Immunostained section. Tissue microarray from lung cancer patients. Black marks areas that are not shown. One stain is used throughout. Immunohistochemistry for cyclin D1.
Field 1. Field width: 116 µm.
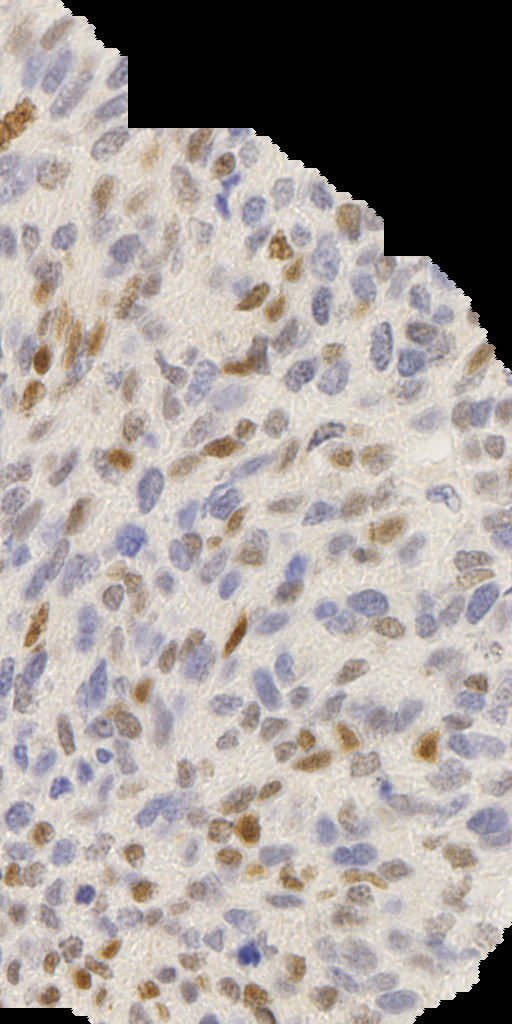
Tissue type: tumor cells.
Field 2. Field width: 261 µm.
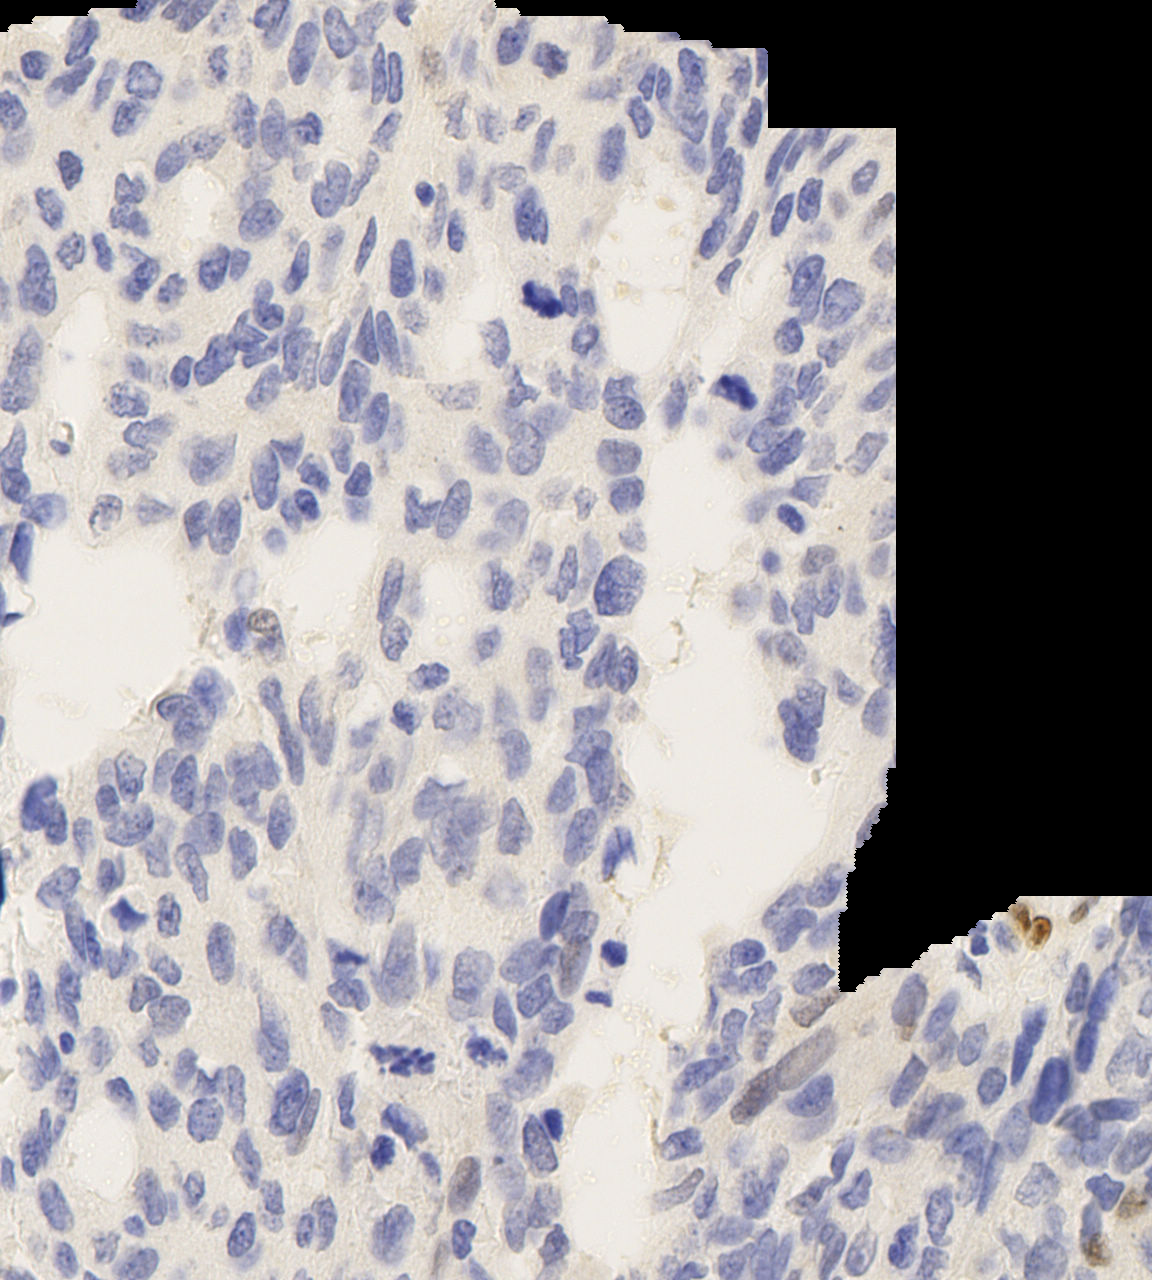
The field consists mainly of tumor cells.
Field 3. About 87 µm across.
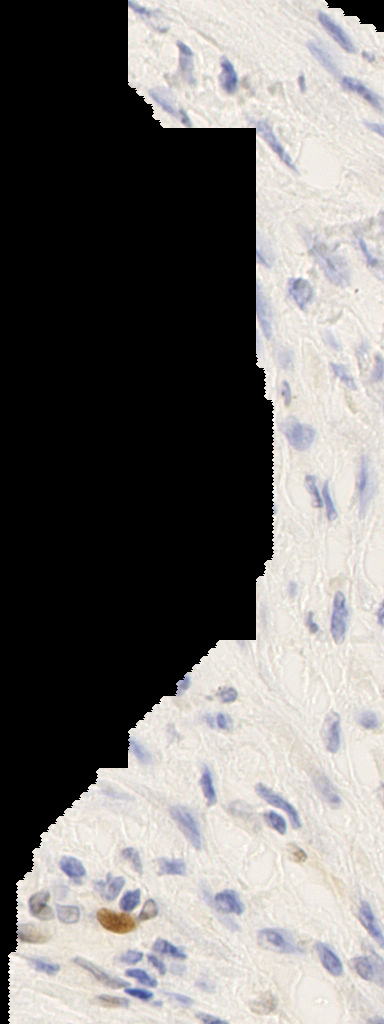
Predominantly stromal tissue.